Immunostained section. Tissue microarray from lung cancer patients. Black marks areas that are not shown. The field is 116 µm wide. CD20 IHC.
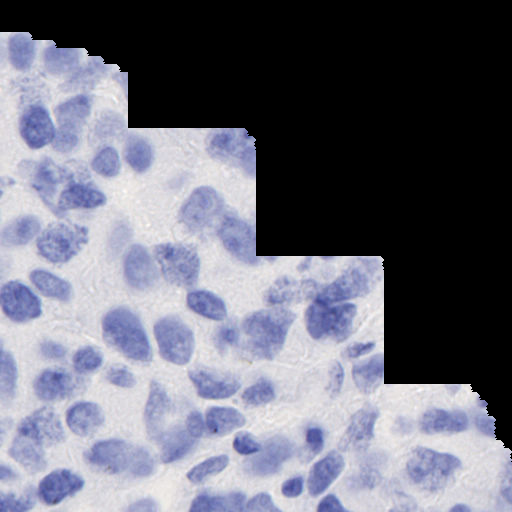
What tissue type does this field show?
Tumor cells.